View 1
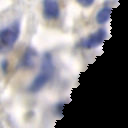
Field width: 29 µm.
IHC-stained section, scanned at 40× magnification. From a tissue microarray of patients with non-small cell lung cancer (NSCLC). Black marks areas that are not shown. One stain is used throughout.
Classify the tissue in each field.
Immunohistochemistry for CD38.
Alveoli.
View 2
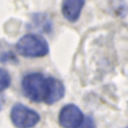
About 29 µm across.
Alveoli.